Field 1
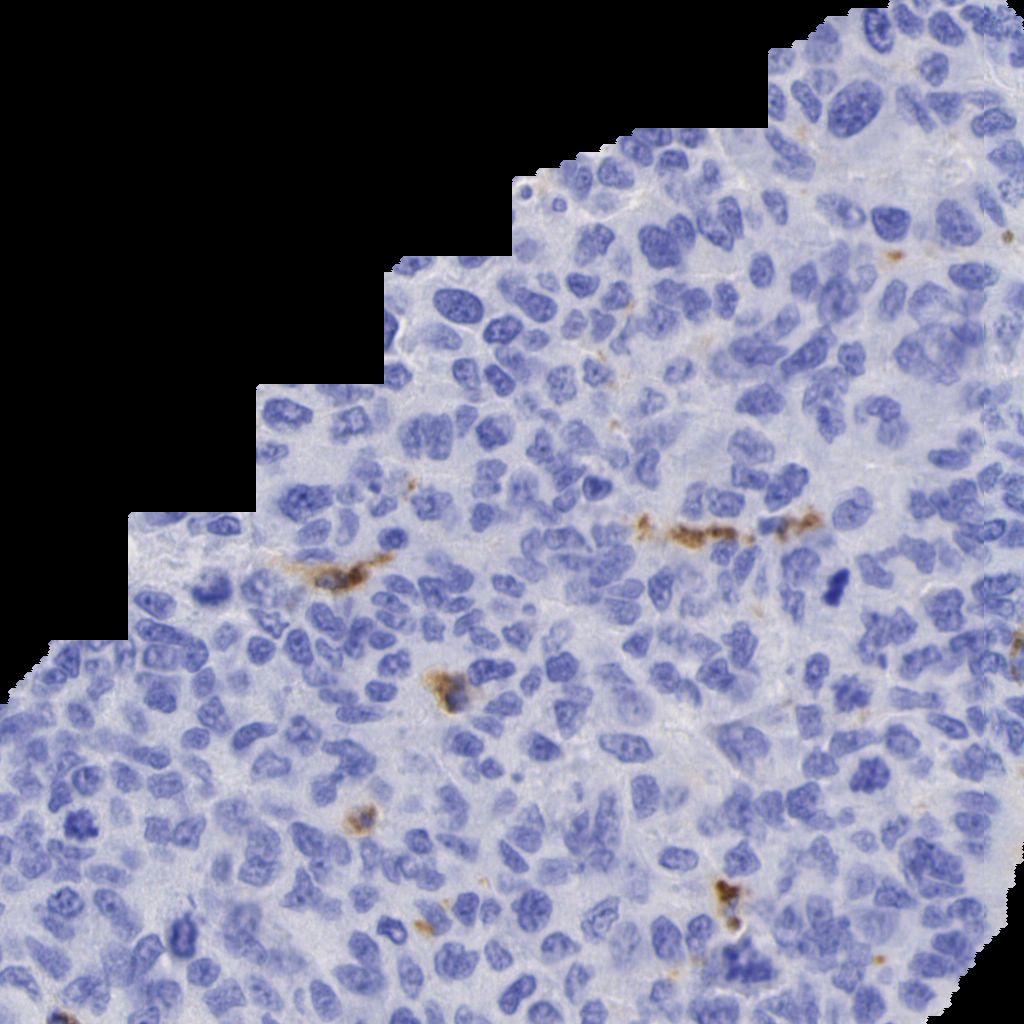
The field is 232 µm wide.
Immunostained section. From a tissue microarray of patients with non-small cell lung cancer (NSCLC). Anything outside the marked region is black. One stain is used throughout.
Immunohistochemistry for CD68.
This field shows tumor cells.
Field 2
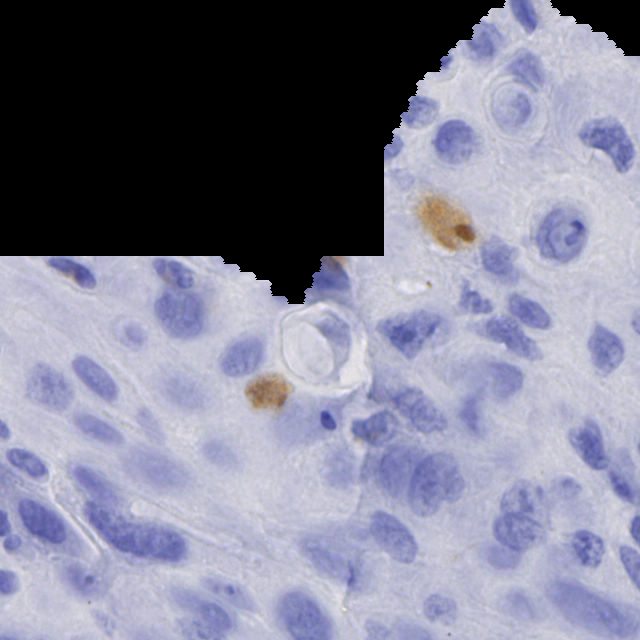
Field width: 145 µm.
Tissue type: tumor cells.